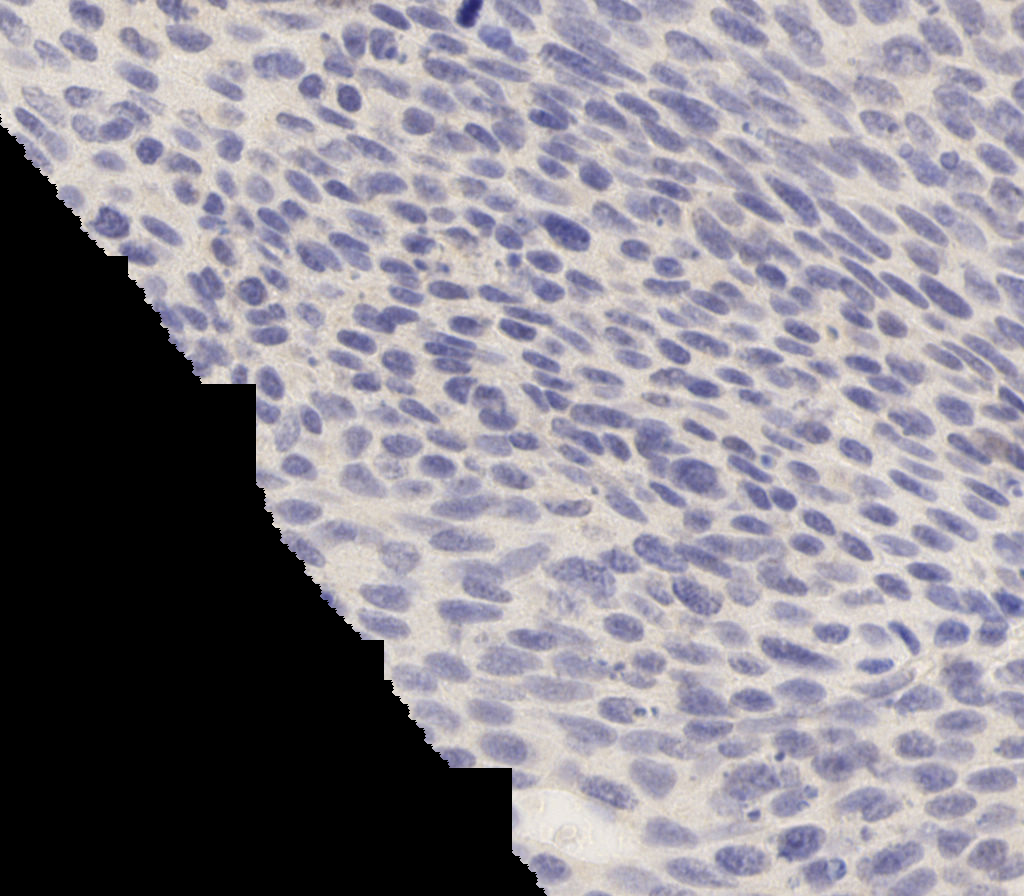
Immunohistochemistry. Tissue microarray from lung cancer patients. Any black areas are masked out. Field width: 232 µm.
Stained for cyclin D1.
Tumor tissue.